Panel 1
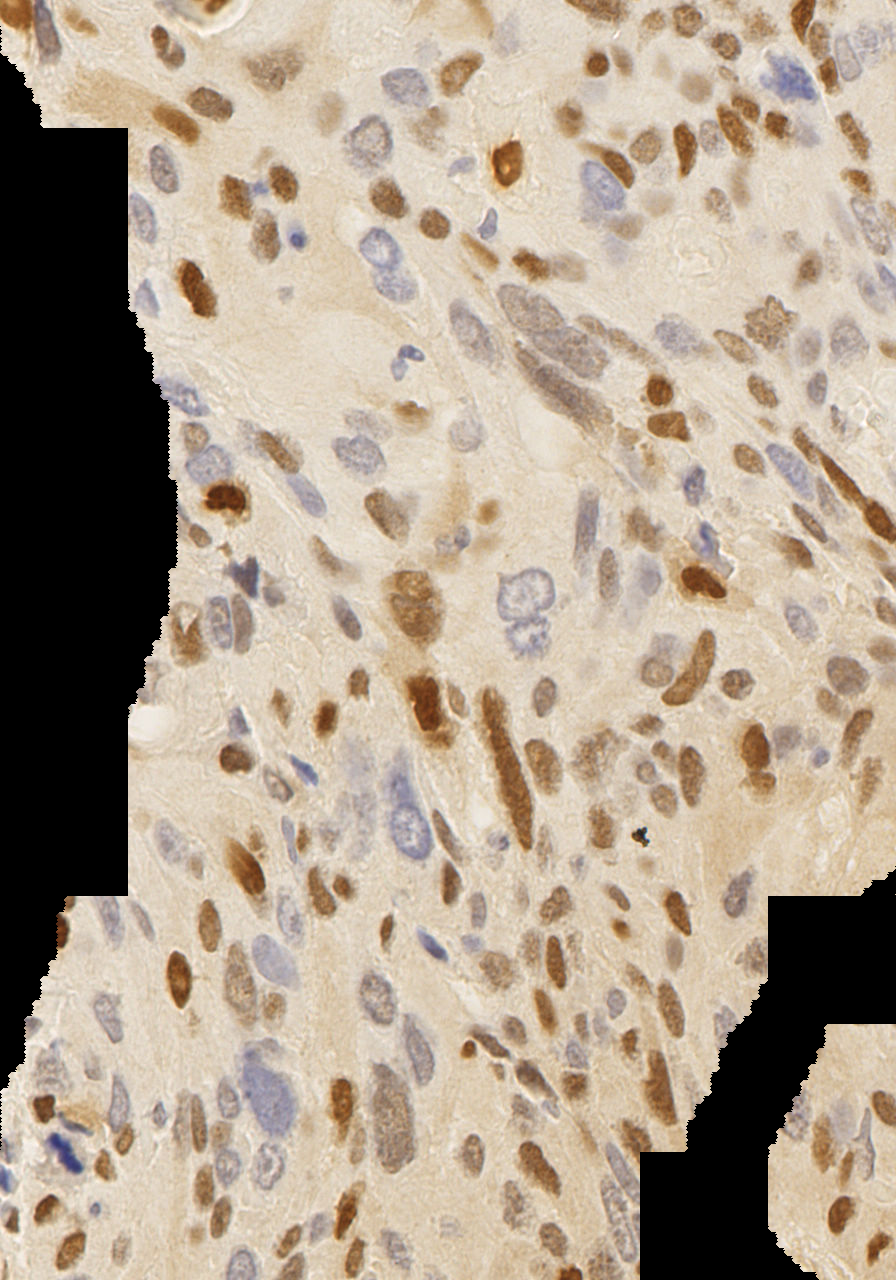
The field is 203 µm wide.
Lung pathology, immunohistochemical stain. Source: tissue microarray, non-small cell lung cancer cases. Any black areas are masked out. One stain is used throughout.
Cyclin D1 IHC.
{"tissue": "tumor"}
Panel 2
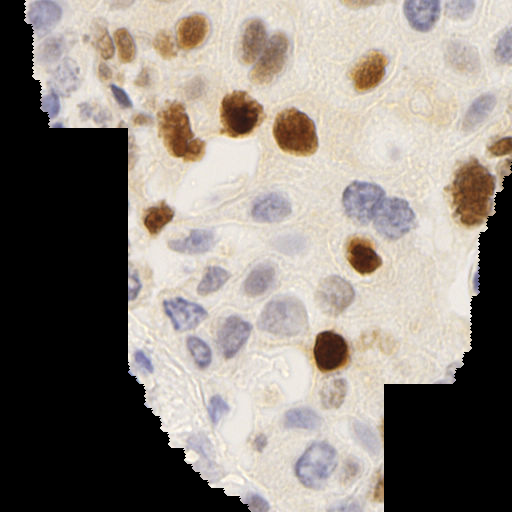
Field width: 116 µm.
{"tissue": "tumor"}